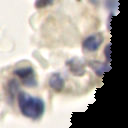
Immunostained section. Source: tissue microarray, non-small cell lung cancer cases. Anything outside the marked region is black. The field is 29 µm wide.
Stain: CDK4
Tissue: alveoli